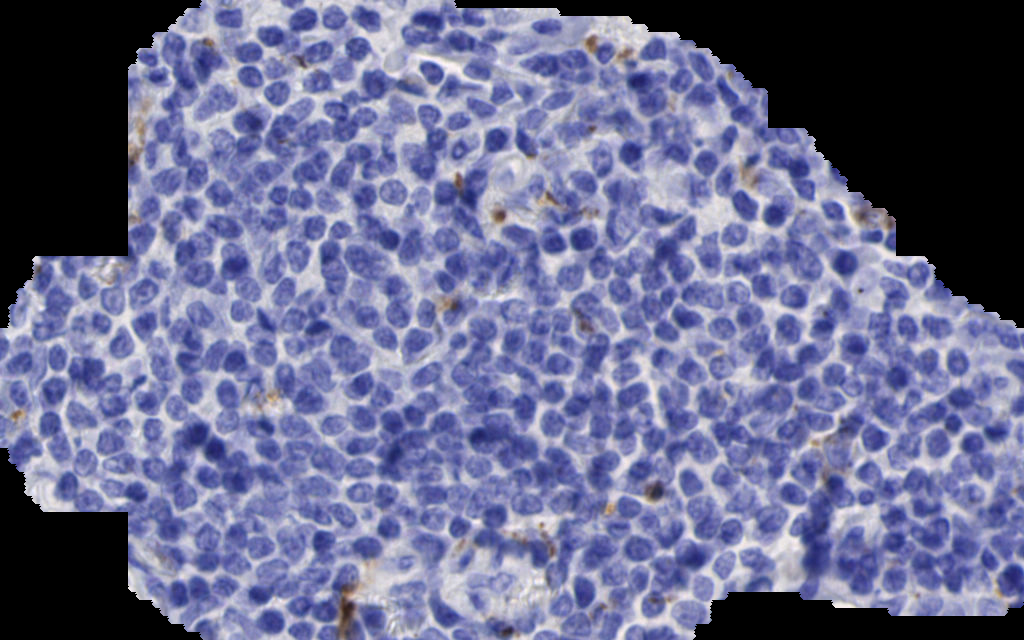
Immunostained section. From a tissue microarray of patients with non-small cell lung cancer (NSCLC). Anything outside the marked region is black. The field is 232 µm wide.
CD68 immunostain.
Tissue type: immune cells.